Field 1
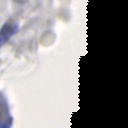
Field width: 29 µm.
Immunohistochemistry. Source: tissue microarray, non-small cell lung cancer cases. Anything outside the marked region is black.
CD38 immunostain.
The field consists mainly of alveoli.
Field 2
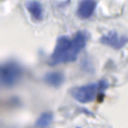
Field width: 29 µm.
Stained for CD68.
Alveoli.